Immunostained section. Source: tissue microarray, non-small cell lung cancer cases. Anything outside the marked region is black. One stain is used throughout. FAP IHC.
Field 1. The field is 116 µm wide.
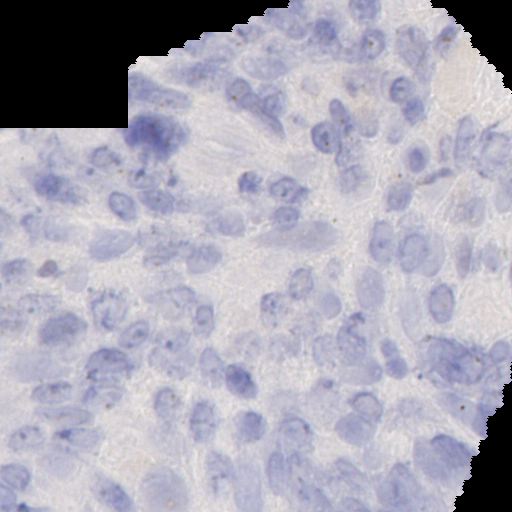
This field shows tumor.
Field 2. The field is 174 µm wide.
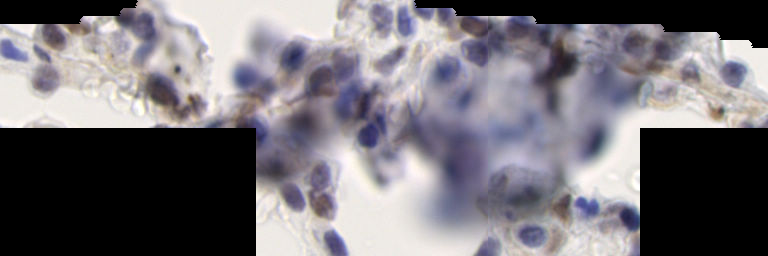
The region was marked as alveoli.
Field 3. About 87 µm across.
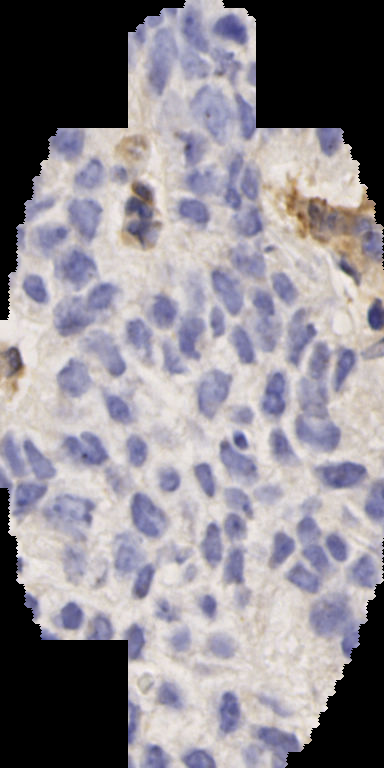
The field consists mainly of tumor.